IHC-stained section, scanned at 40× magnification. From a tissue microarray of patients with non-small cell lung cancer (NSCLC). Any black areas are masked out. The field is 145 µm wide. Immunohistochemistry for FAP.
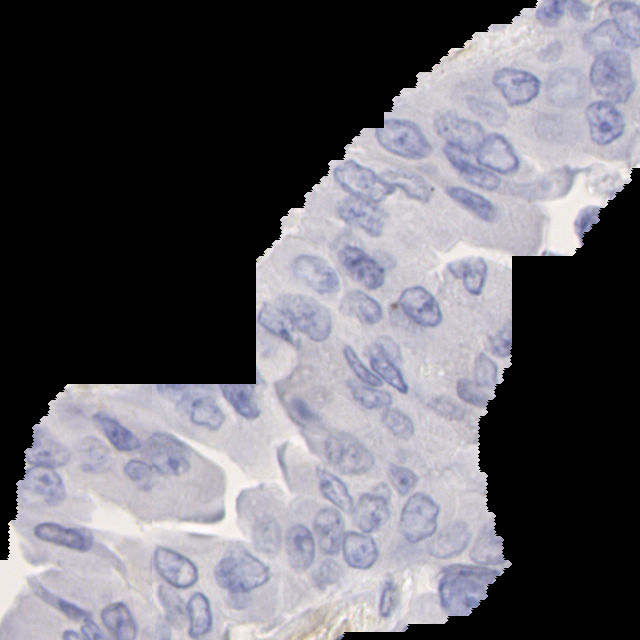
Predominantly tumor tissue.